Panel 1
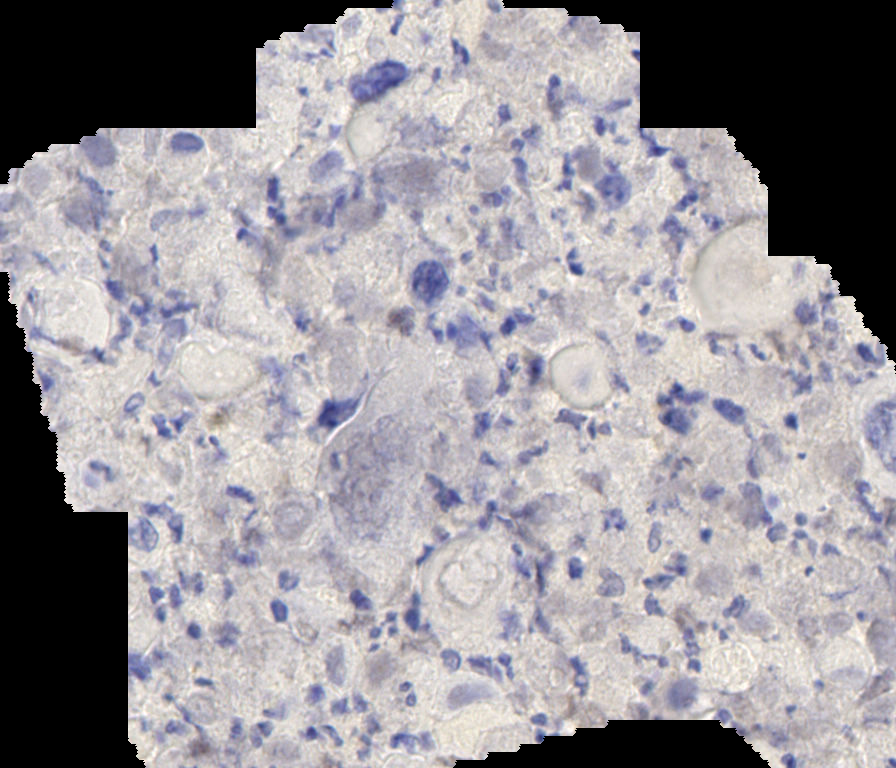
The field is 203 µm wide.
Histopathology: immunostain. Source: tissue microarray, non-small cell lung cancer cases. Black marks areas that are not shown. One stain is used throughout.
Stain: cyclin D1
Tissue: necrosis
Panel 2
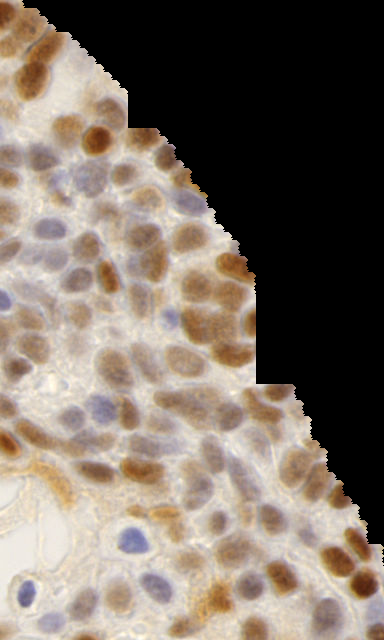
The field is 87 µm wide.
Tissue: tumor
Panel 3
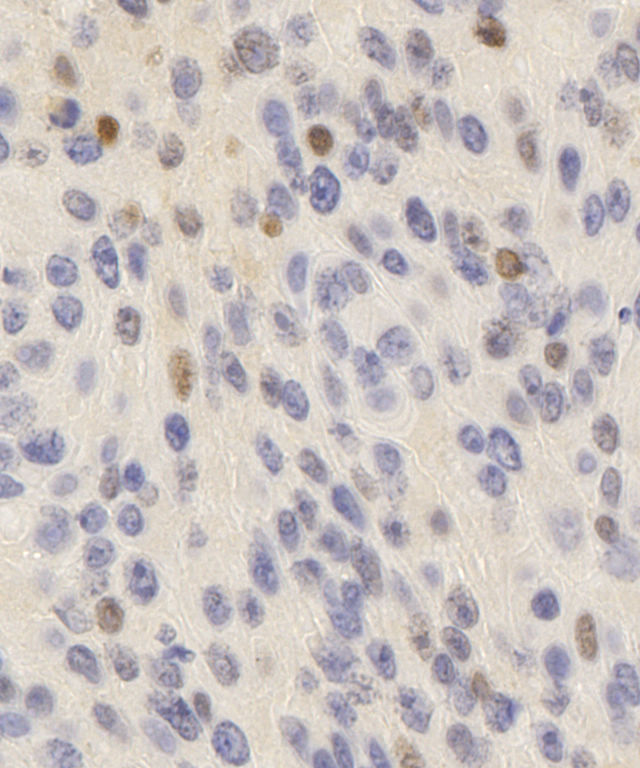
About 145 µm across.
Tissue: tumor
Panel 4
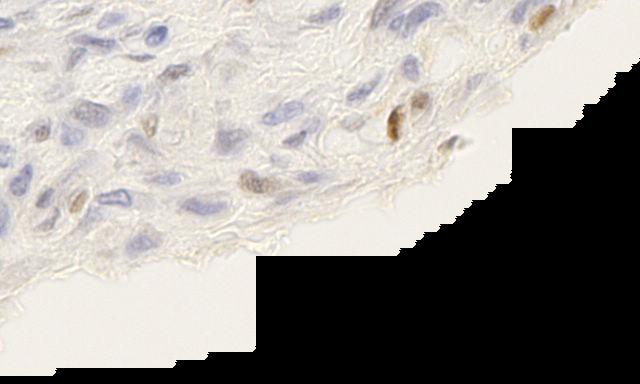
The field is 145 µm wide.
Tissue: stroma